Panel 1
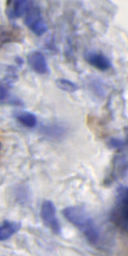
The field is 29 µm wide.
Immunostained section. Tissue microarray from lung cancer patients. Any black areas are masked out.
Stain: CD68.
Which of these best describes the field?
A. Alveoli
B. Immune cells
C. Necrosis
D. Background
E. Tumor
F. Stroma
A. Alveoli
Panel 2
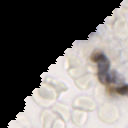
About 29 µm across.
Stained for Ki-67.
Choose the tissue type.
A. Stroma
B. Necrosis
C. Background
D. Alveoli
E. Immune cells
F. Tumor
D. Alveoli